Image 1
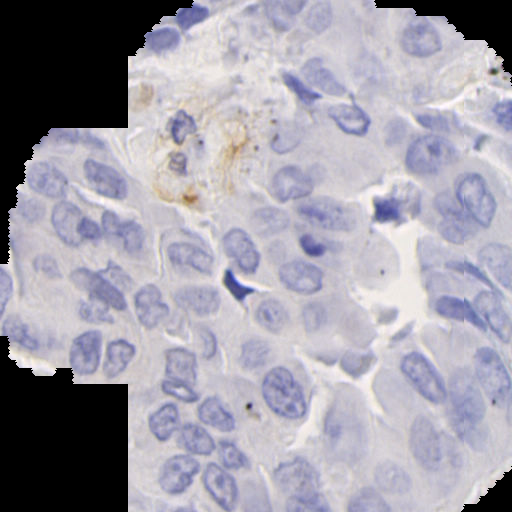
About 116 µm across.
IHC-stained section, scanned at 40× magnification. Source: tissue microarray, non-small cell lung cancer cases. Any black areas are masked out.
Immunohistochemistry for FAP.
Tissue type: tumor tissue.
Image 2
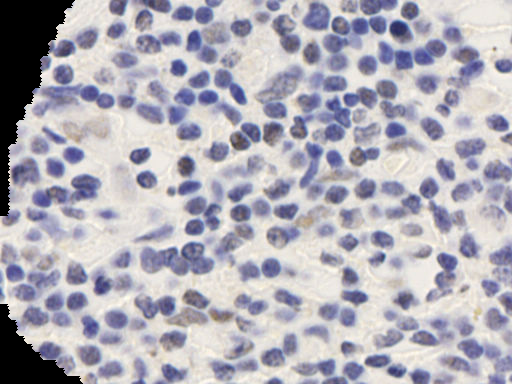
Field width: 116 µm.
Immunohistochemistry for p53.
Predominantly immune cells.
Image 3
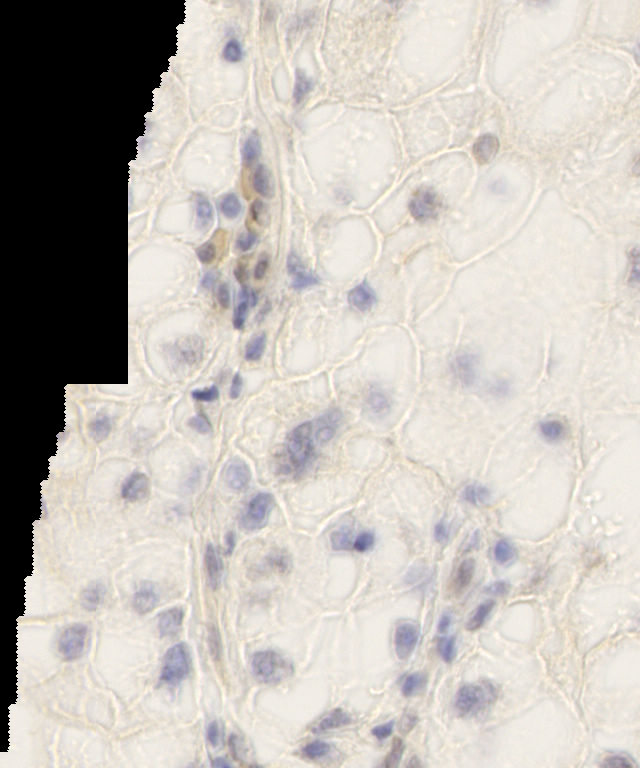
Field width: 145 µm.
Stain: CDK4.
Tissue type: tumor tissue.